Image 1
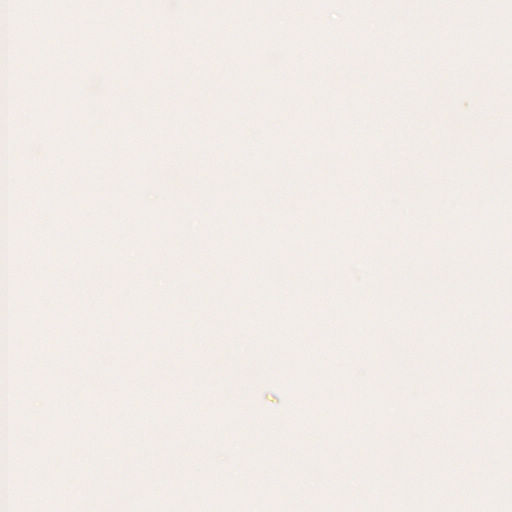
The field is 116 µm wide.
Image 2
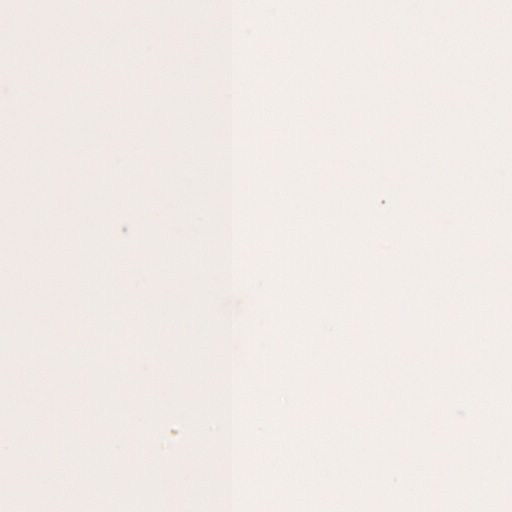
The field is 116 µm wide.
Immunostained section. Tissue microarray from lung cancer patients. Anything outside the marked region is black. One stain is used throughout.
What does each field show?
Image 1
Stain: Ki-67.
Background.
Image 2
Background.